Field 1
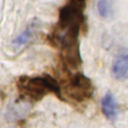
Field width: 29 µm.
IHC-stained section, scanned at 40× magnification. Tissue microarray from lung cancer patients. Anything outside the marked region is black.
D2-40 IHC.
Tissue type: alveoli.
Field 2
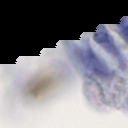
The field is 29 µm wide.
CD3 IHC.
This field shows alveoli.
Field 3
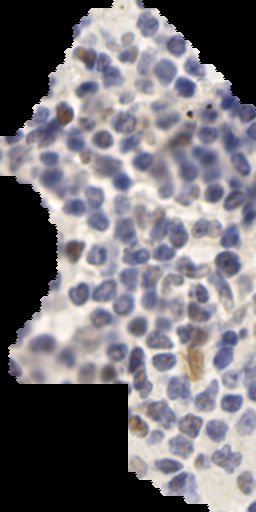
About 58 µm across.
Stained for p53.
Predominantly immune cells.
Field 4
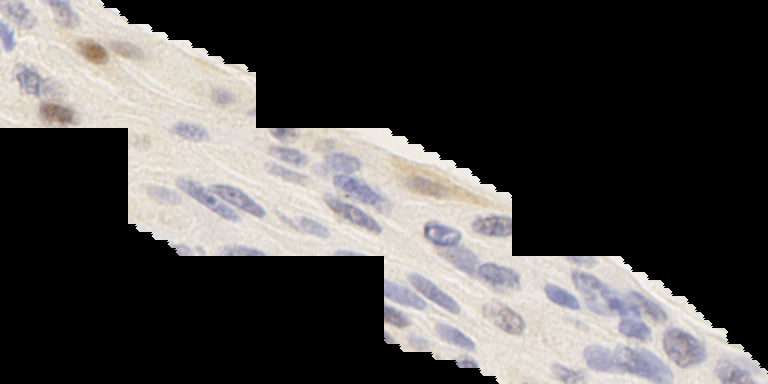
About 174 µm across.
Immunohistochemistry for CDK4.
The field consists mainly of tumor.